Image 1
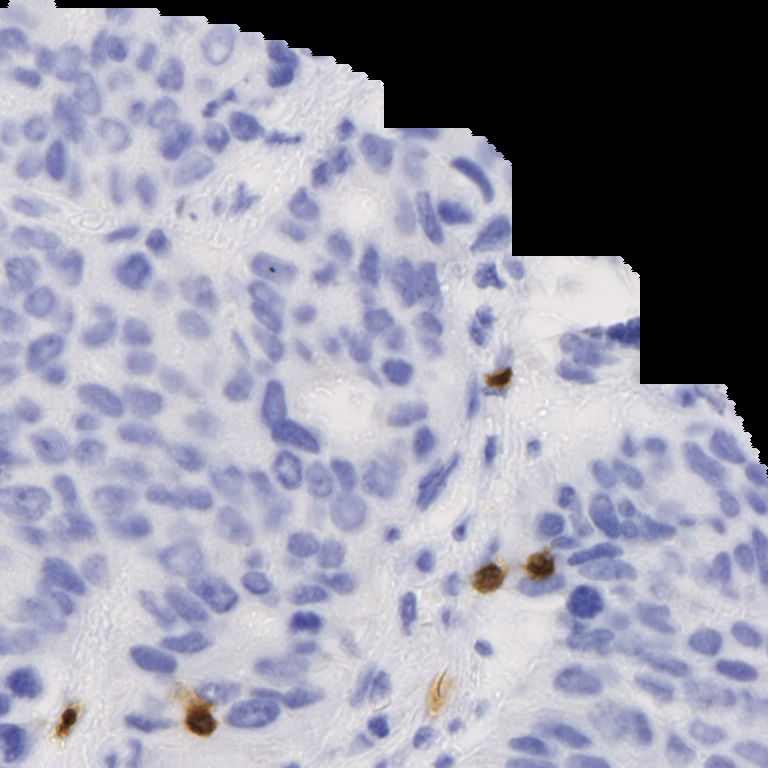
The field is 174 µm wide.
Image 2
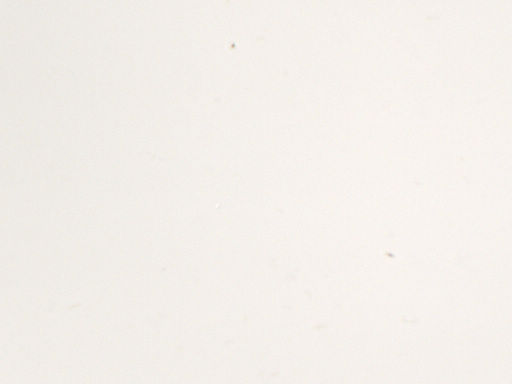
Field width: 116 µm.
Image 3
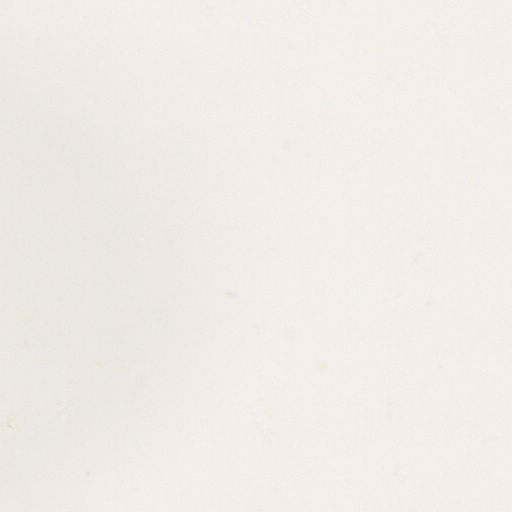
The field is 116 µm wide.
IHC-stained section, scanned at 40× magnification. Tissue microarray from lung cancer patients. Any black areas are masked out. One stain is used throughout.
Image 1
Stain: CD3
Tissue: tumor
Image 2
Tissue: background
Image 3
Tissue: background